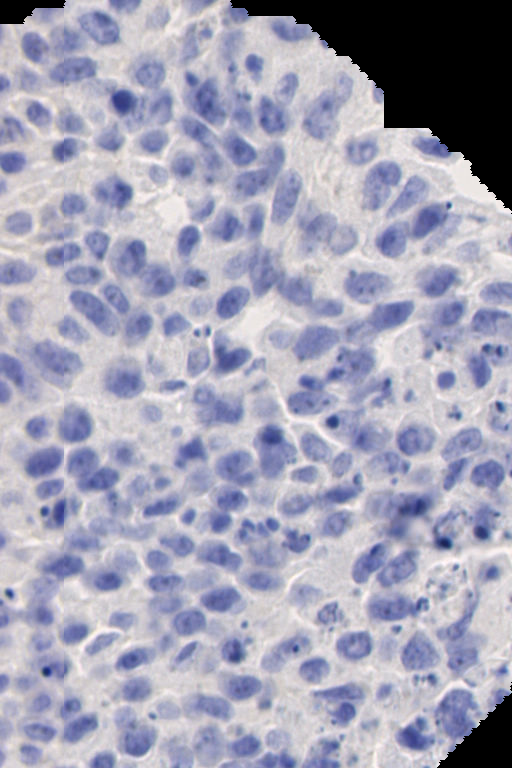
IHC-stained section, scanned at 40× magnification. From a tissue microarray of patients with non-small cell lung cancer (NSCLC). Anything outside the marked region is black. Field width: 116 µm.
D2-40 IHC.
Predominantly tumor.